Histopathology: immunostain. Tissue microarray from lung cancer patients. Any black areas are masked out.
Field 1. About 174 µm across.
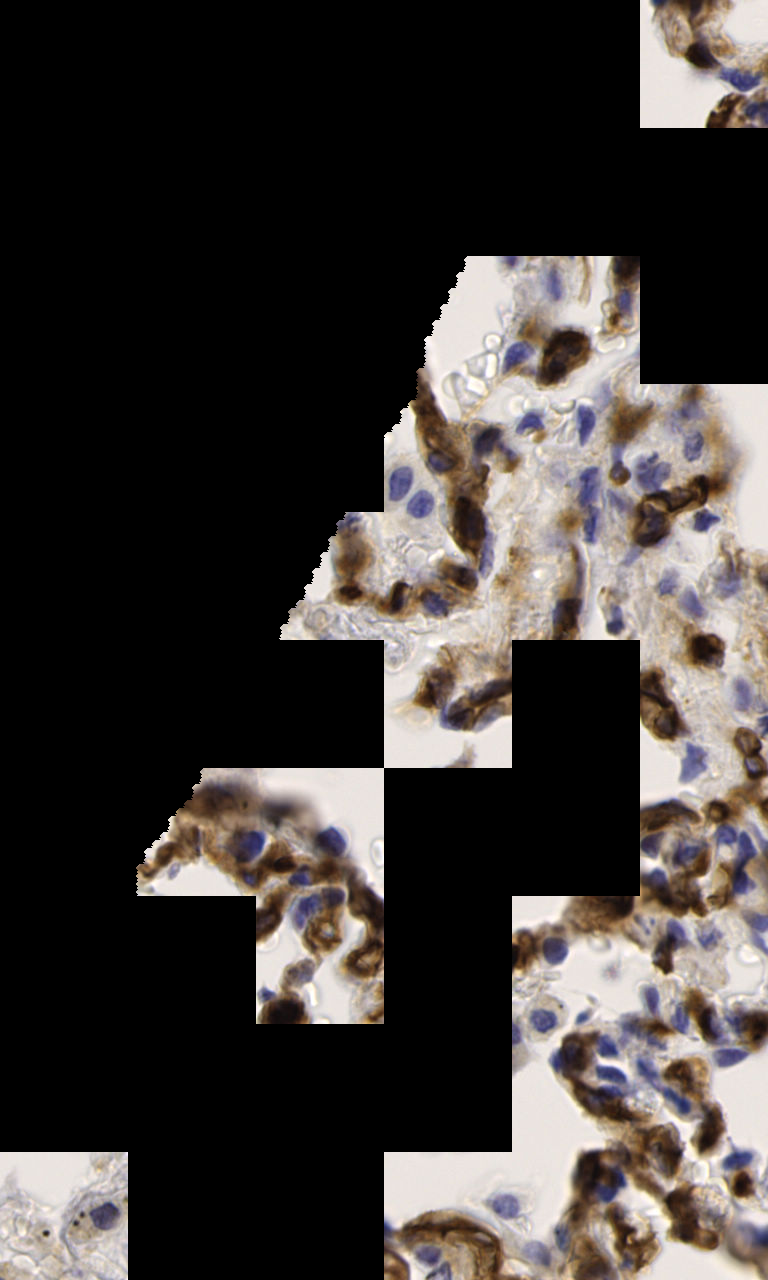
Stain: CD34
Tissue: alveoli
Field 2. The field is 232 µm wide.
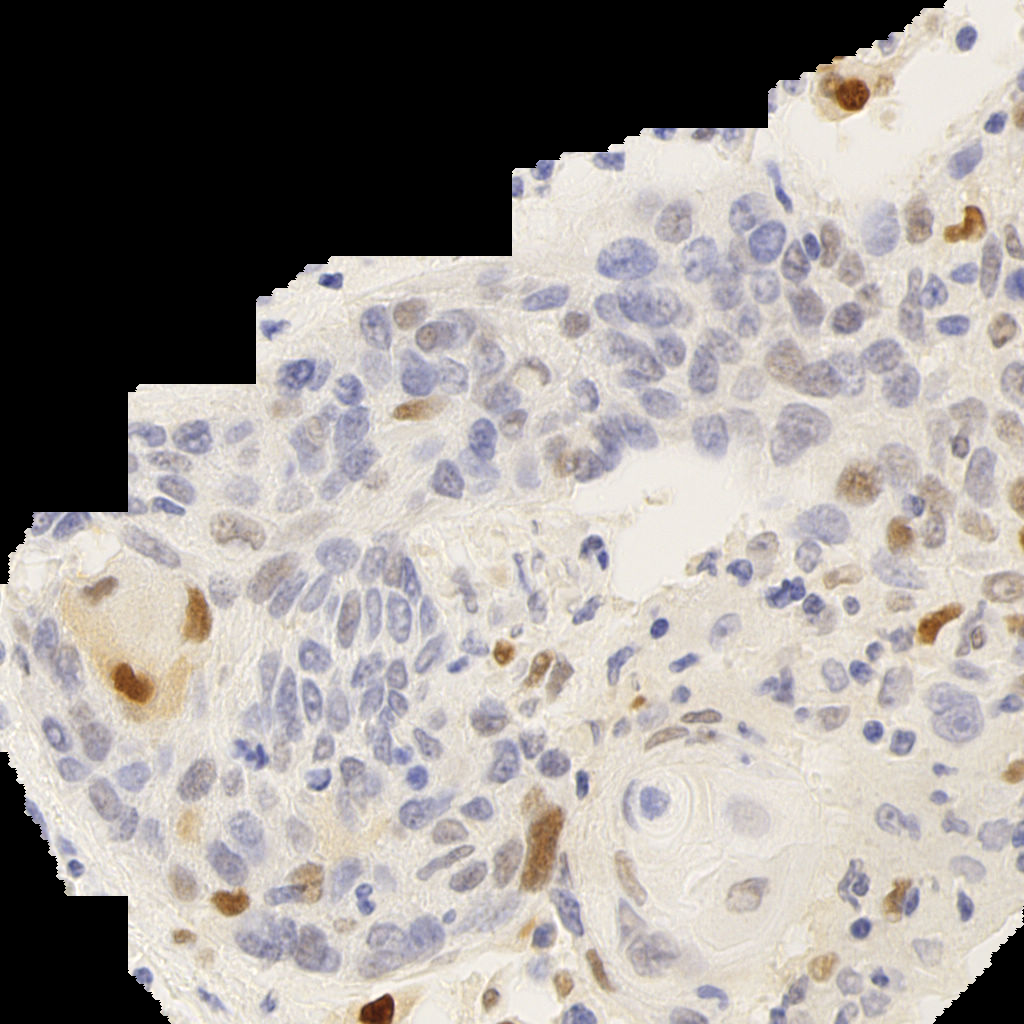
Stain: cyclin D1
Tissue: tumor
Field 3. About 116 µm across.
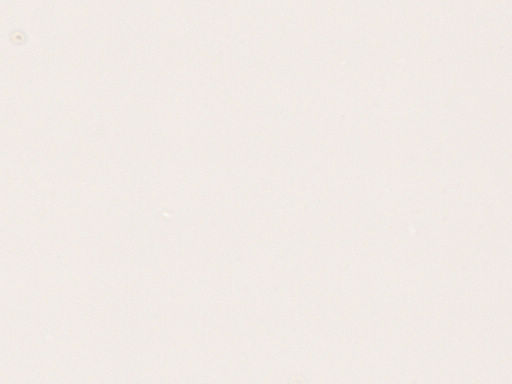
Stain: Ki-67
Tissue: background